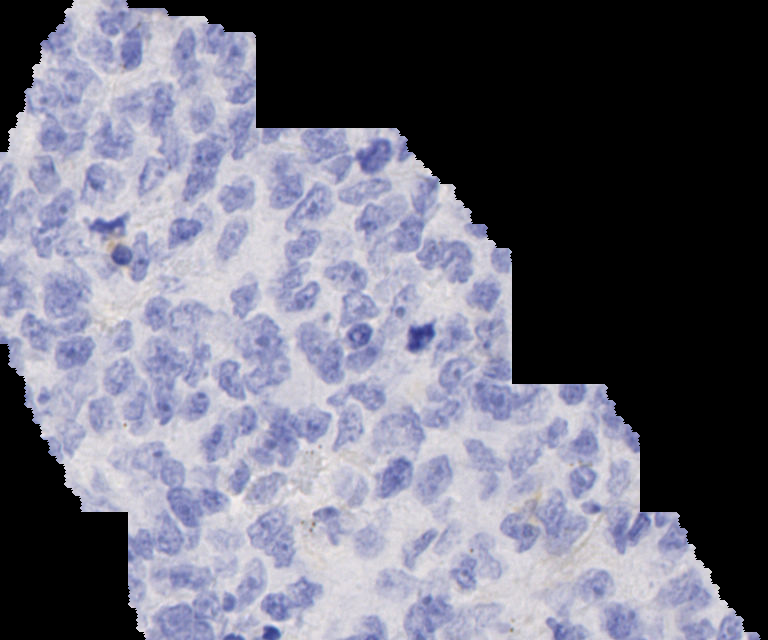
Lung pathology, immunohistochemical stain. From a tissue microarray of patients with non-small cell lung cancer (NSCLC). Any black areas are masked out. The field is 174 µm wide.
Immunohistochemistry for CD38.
The field consists mainly of tumor cells.